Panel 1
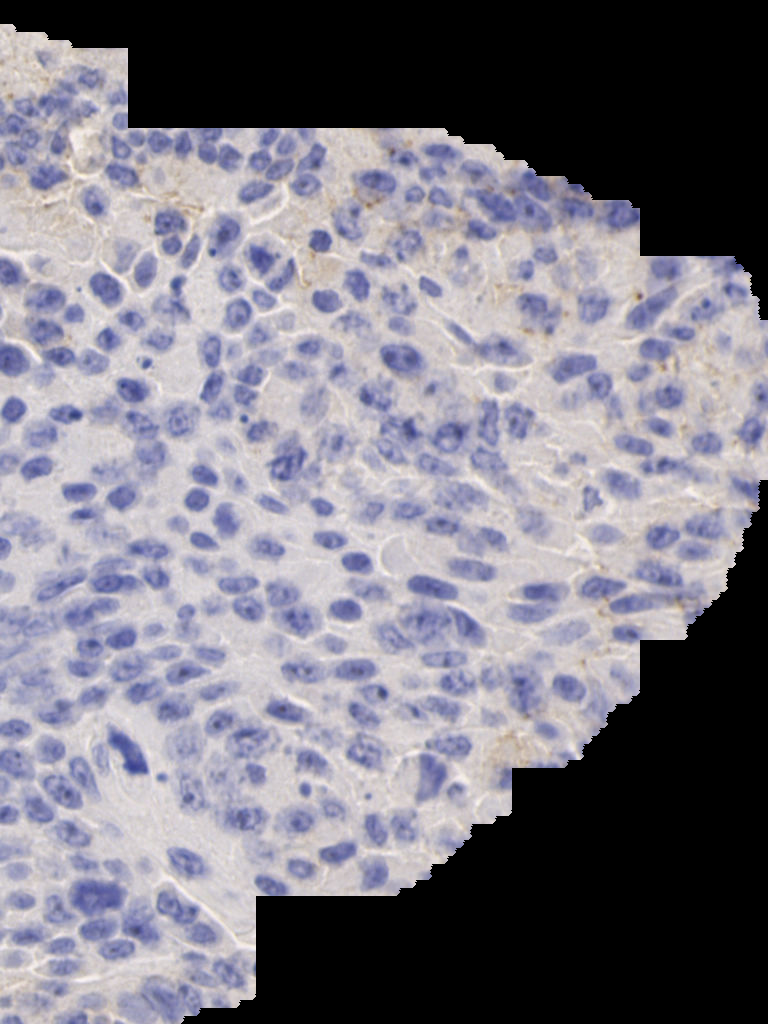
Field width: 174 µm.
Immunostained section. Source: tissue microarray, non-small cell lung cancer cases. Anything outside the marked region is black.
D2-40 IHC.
{"tissue": "tumor"}
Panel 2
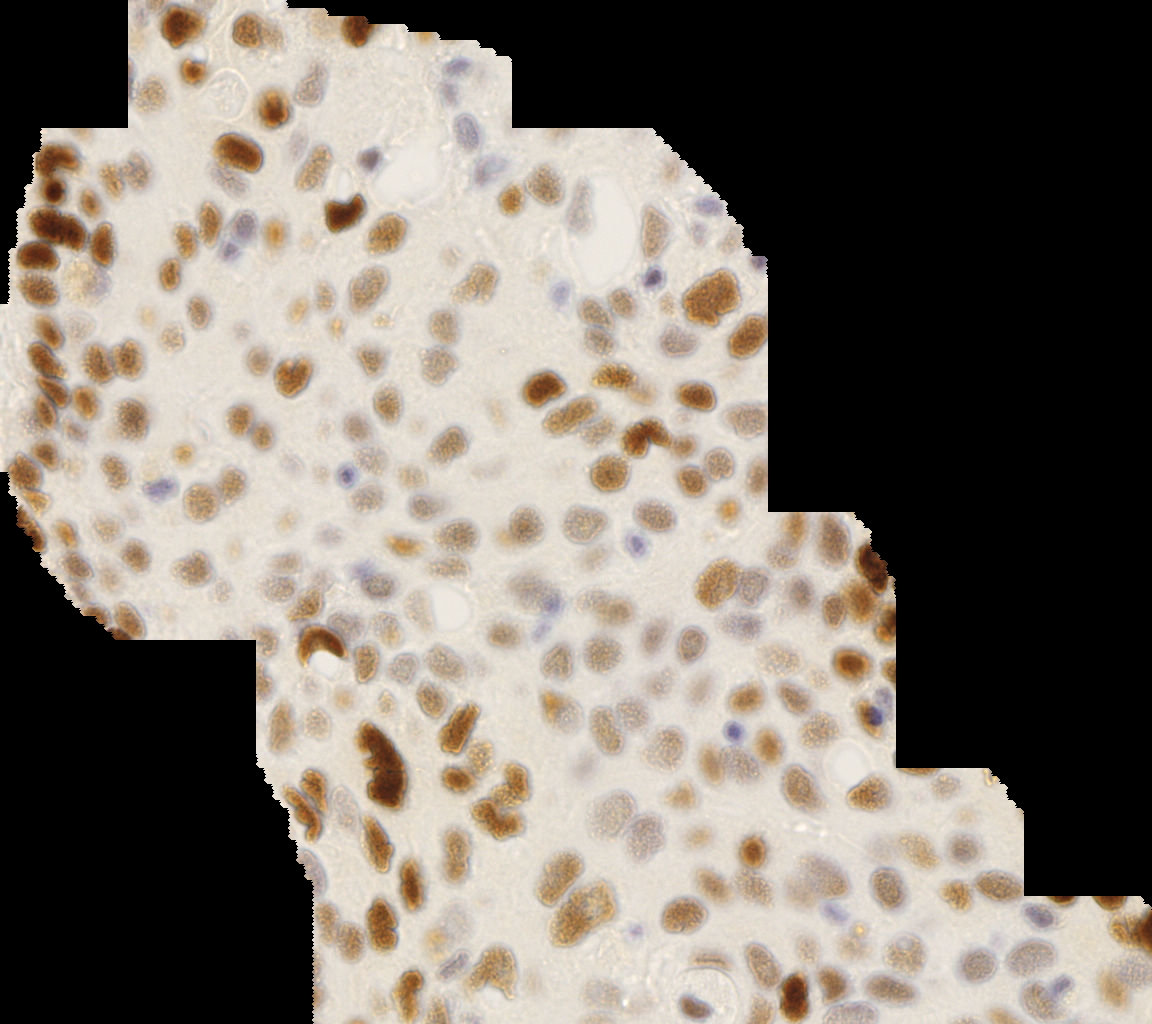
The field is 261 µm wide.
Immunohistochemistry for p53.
{"tissue": "tumor"}
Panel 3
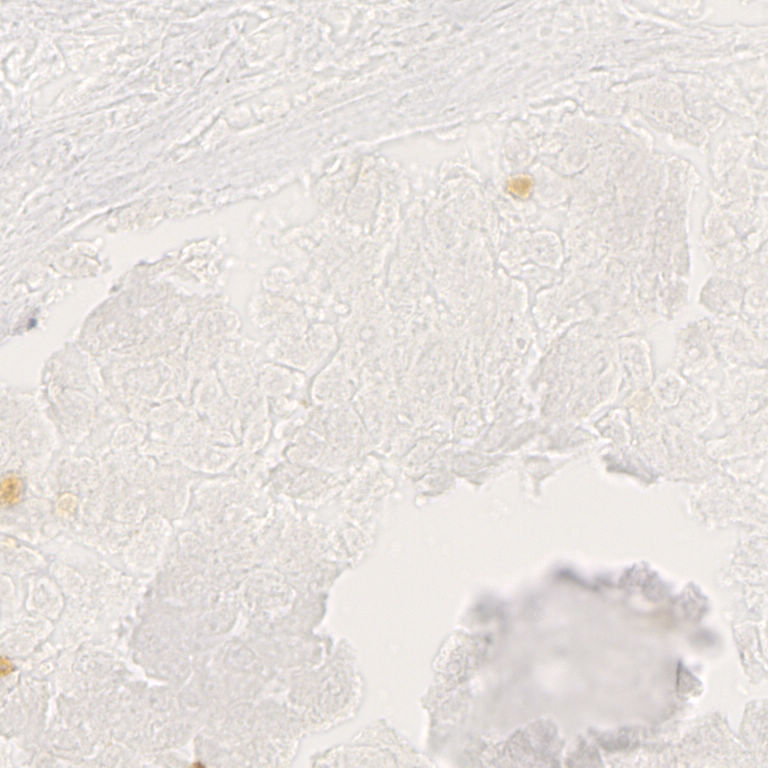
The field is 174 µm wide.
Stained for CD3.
{"tissue": "necrosis"}